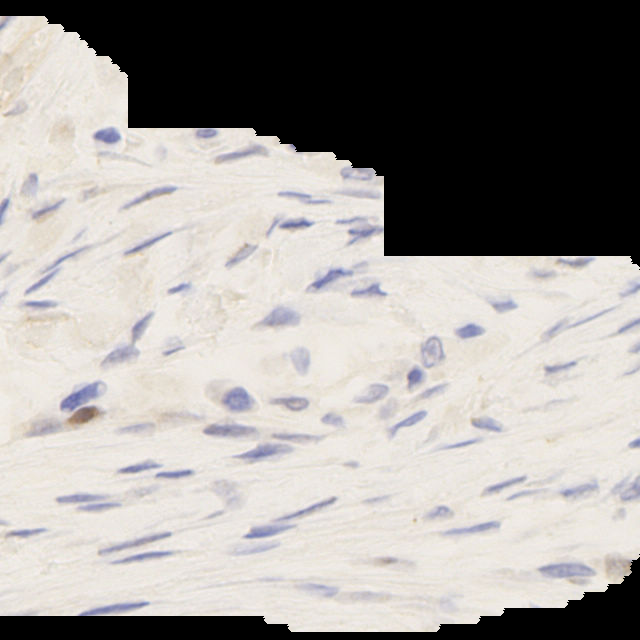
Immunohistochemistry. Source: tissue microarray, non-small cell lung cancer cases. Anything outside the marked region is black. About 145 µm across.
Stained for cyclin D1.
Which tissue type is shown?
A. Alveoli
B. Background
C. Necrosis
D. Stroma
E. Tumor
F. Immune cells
D. Stroma